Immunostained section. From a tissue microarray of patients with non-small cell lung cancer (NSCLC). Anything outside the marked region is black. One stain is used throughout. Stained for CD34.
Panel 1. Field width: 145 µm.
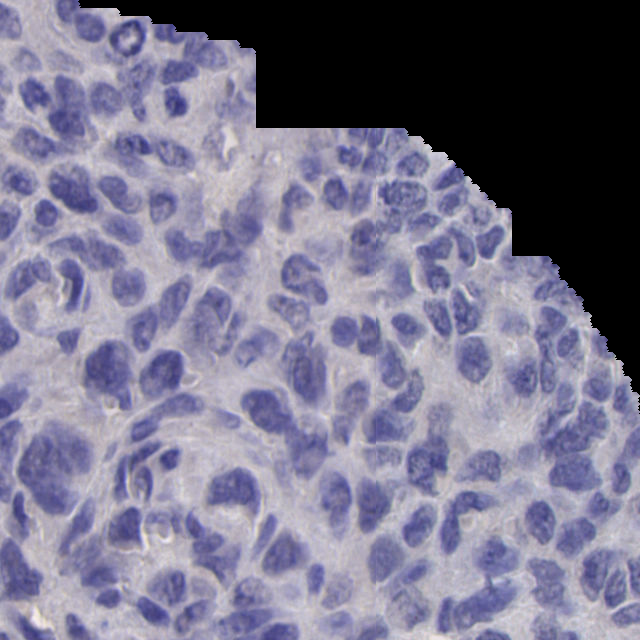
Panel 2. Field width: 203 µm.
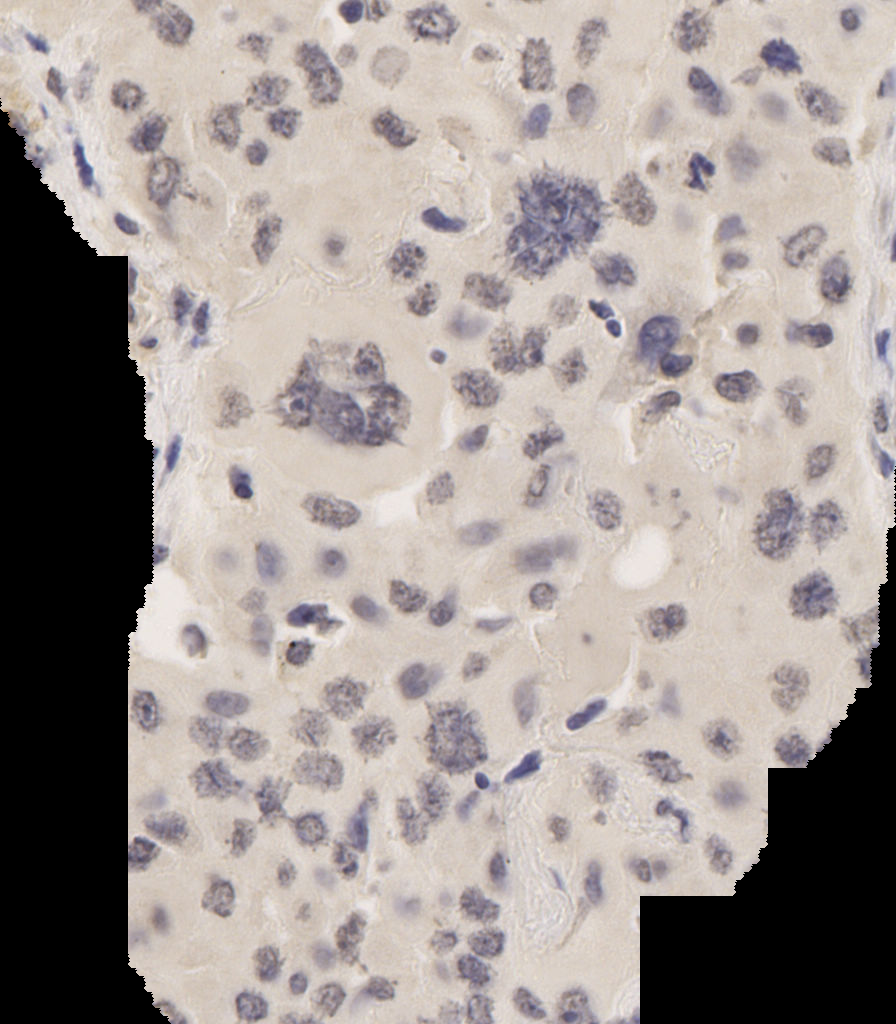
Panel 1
This field shows tumor cells.
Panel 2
Tumor cells.